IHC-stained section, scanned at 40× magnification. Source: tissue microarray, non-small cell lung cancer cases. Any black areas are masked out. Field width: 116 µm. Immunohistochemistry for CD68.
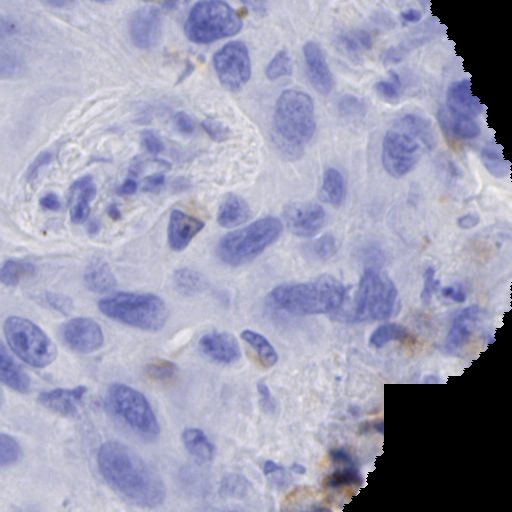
Tumor tissue.